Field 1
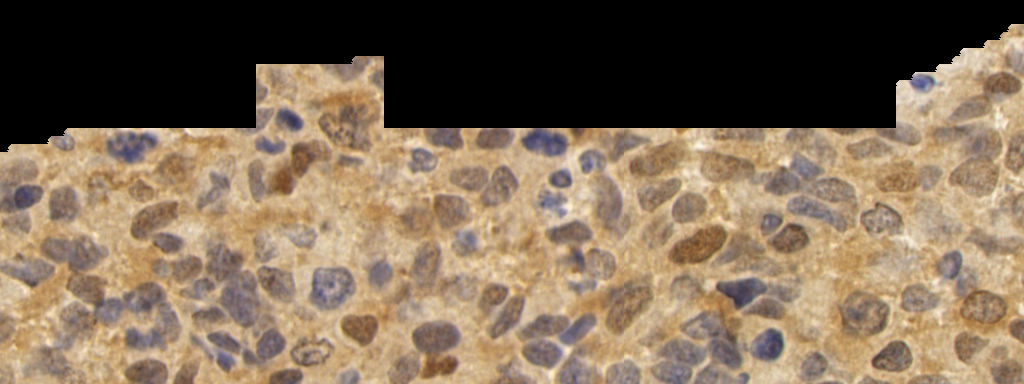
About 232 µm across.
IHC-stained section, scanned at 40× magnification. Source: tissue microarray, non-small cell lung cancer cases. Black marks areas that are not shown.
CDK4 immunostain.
This field shows tumor tissue.
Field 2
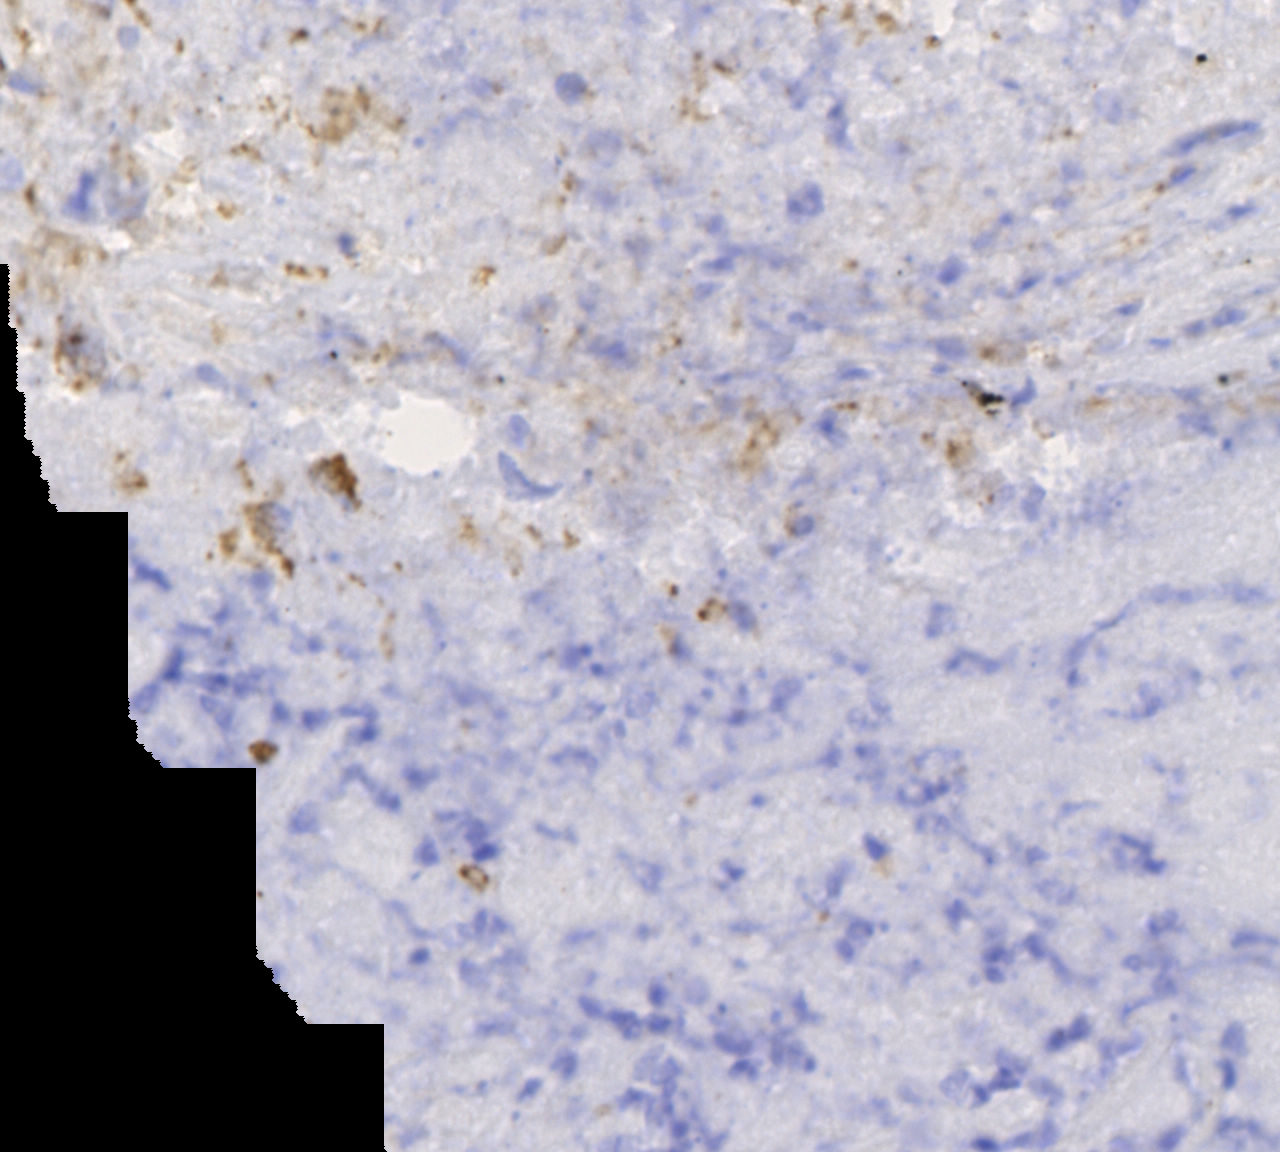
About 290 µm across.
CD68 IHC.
The region was marked as necrosis.
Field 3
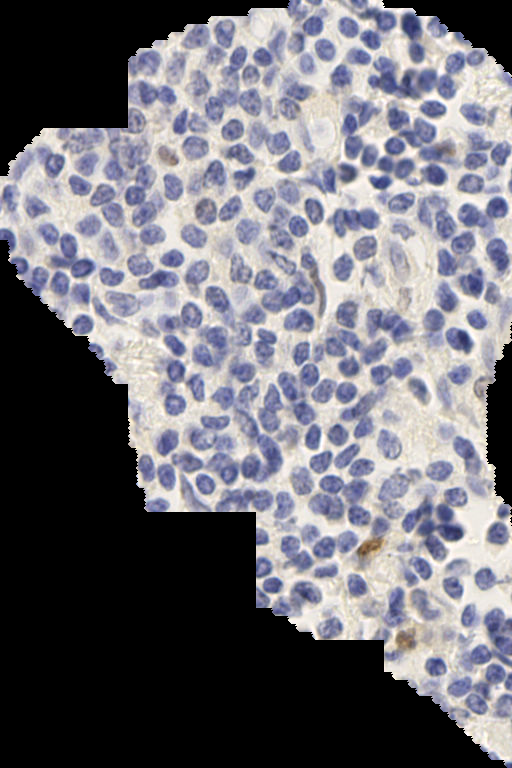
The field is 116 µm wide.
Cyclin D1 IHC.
The field consists mainly of immune cells.